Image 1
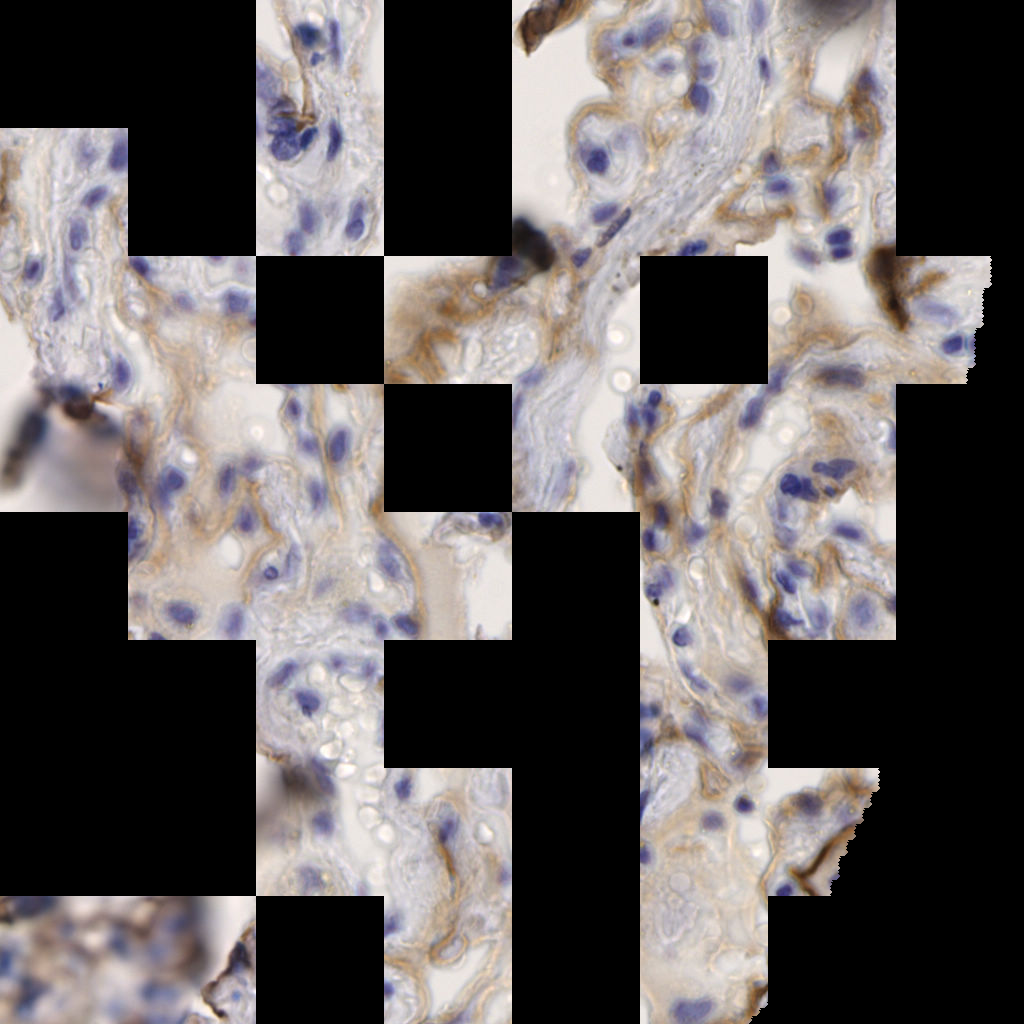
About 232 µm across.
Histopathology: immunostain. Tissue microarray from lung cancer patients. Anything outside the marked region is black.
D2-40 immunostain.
Alveoli.
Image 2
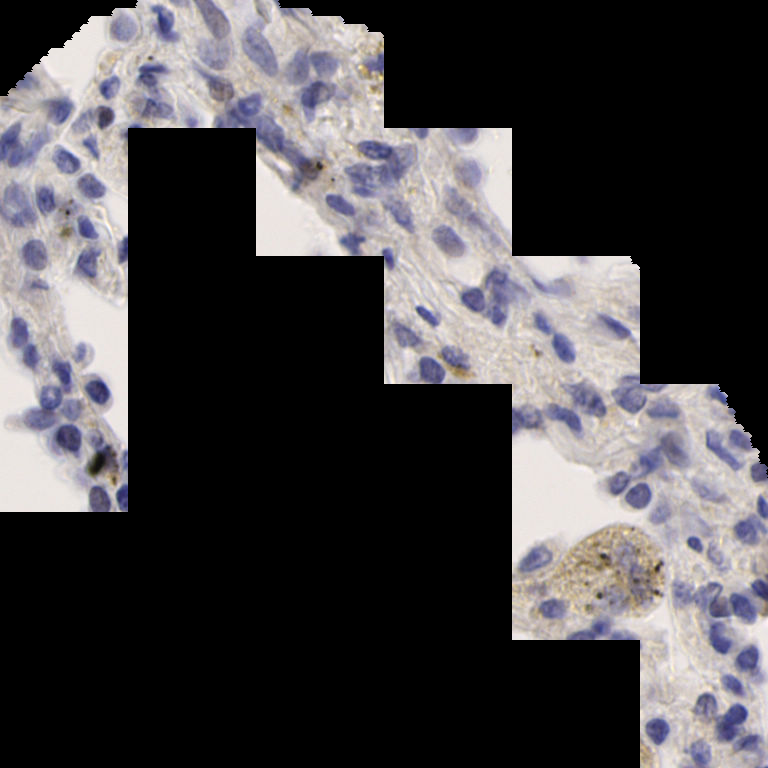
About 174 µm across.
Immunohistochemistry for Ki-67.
Alveoli.
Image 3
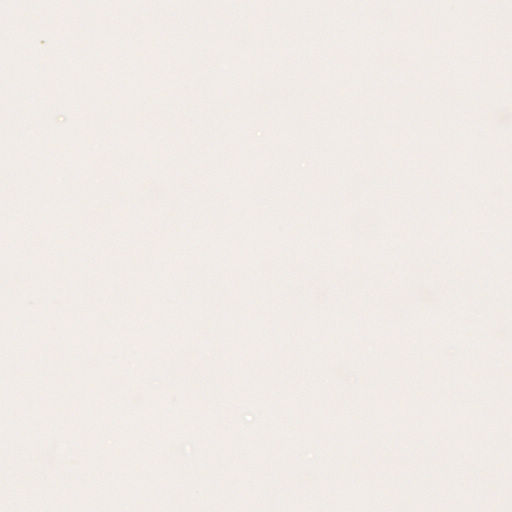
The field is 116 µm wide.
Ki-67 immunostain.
Tissue type: background.
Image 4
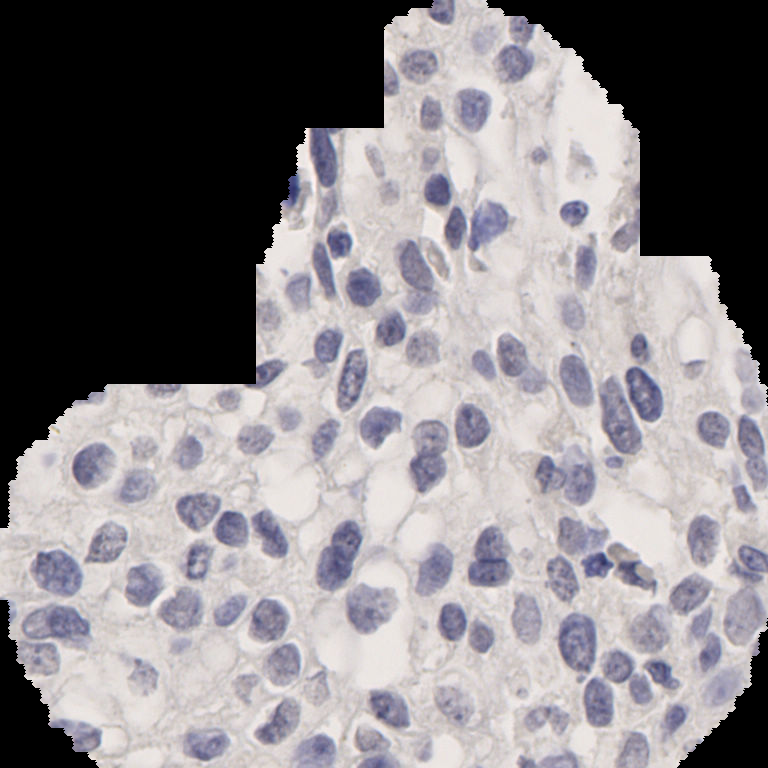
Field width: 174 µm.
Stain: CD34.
This field shows tumor tissue.